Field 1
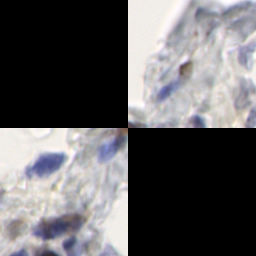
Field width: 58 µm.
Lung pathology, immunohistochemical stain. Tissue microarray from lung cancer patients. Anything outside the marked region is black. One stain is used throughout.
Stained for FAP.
This field shows alveoli.
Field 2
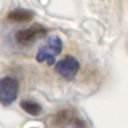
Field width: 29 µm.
The field consists mainly of alveoli.
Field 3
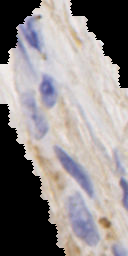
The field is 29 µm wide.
This field shows stroma.